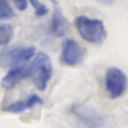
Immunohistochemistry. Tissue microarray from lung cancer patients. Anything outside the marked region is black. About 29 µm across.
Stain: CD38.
Alveolar tissue.